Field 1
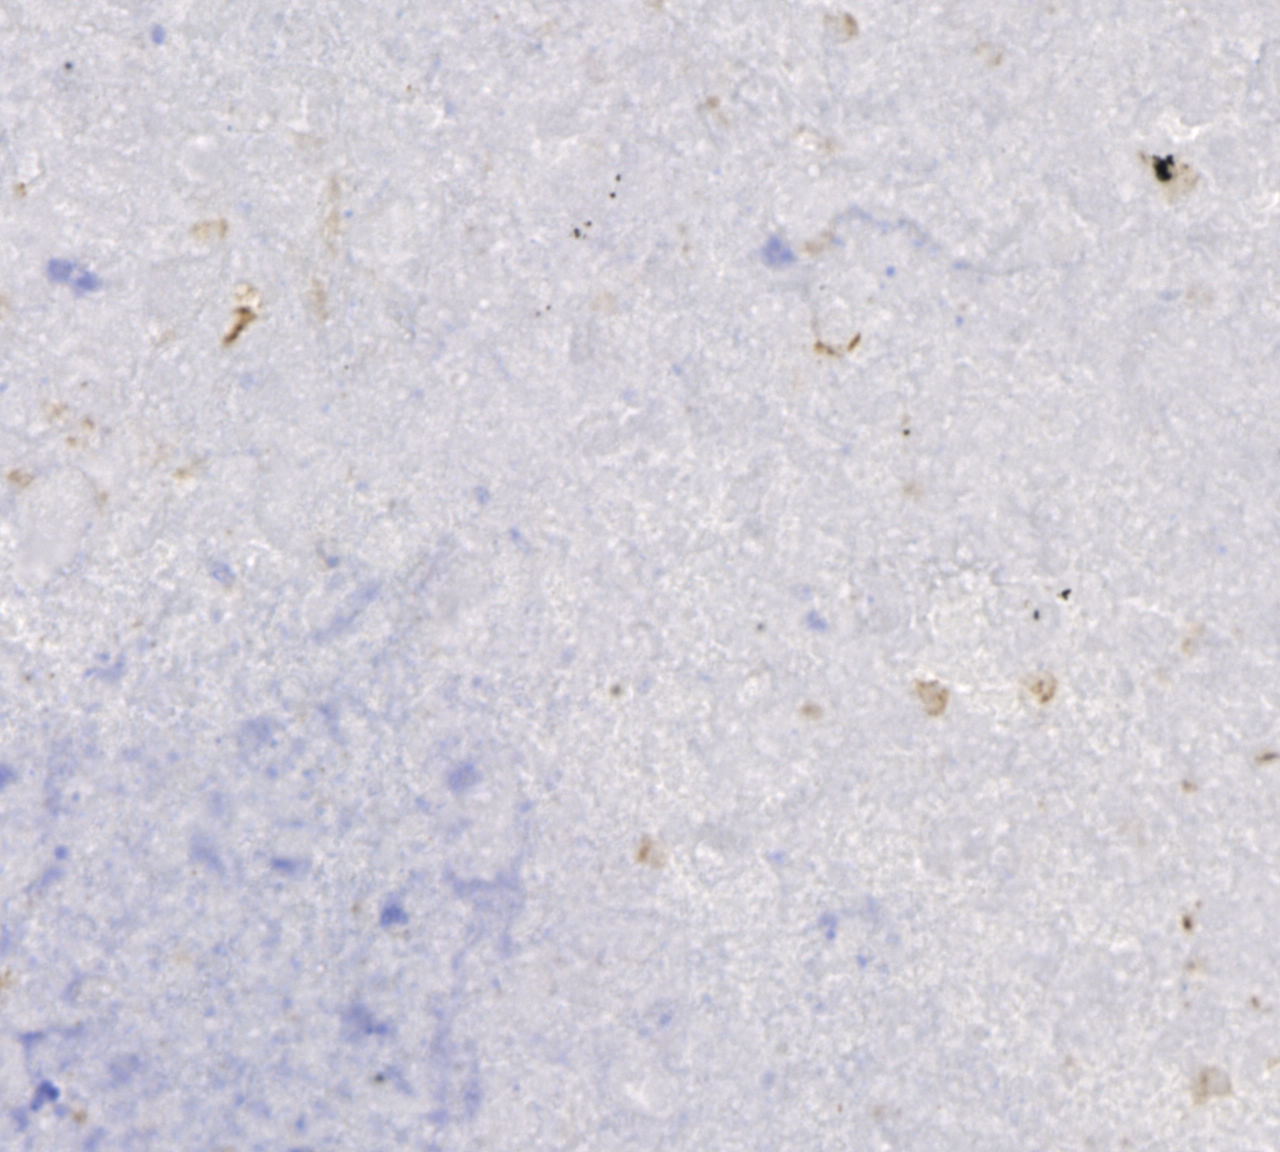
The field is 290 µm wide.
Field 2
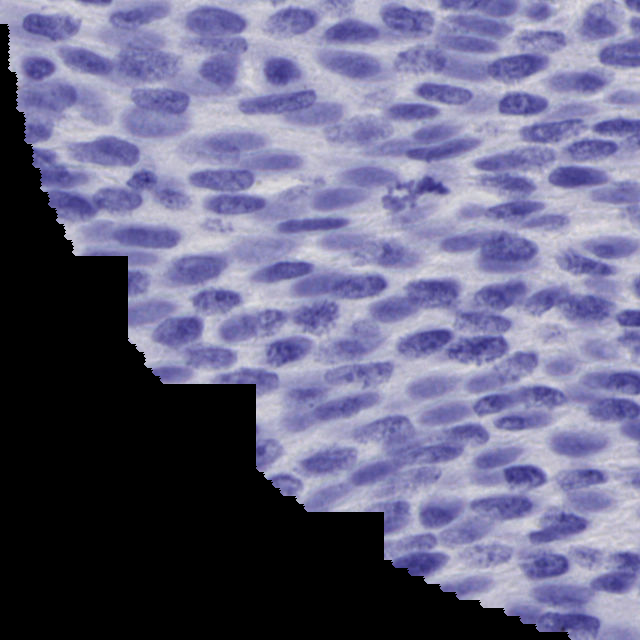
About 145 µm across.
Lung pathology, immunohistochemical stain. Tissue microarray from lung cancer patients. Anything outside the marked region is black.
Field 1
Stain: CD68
Tissue: necrosis
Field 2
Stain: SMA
Tissue: tumor